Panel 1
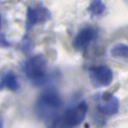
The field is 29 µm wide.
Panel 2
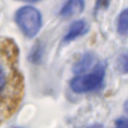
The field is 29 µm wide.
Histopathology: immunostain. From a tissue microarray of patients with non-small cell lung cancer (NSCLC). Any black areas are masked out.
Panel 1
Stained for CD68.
{"tissue": "alveoli"}
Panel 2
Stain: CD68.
{"tissue": "alveoli"}